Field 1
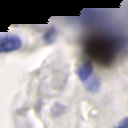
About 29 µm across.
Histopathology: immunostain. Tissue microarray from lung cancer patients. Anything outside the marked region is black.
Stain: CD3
Tissue: alveoli
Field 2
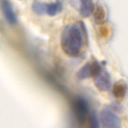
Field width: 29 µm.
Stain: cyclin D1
Tissue: alveoli
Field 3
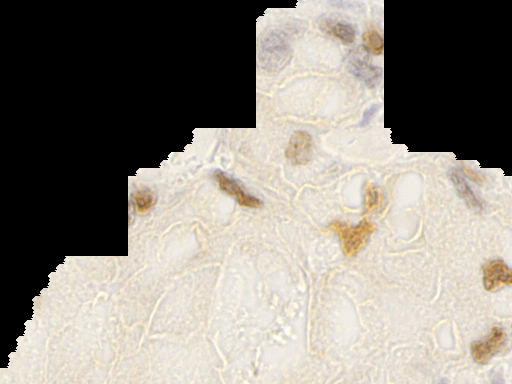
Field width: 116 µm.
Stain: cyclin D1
Tissue: tumor
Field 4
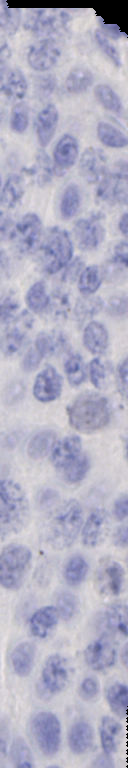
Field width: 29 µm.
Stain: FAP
Tissue: tumor